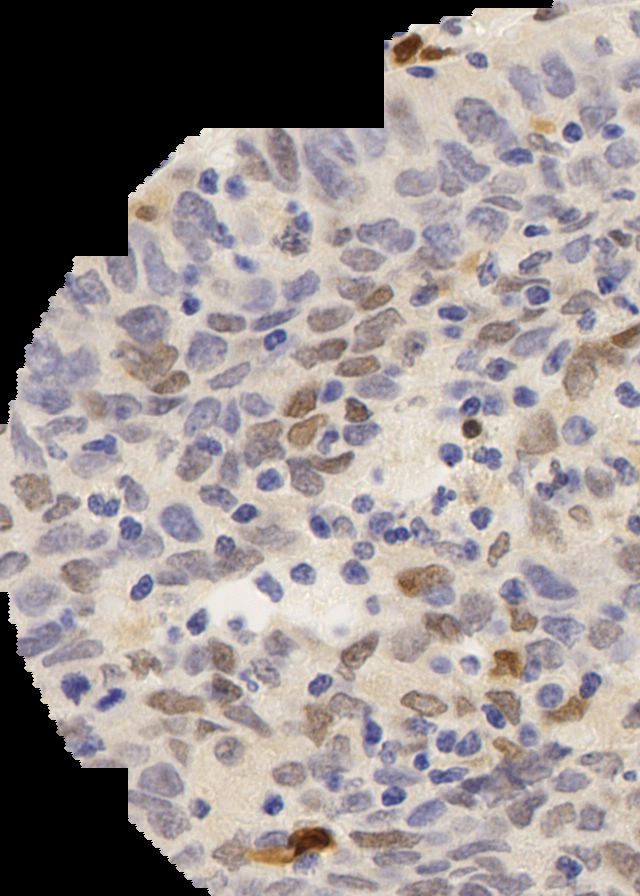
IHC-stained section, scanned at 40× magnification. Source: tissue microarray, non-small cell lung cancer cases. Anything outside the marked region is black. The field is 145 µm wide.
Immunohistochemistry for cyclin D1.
{"tissue": "tumor"}